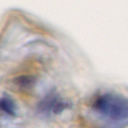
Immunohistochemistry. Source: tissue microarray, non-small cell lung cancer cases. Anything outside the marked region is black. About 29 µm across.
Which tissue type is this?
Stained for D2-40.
Alveoli.